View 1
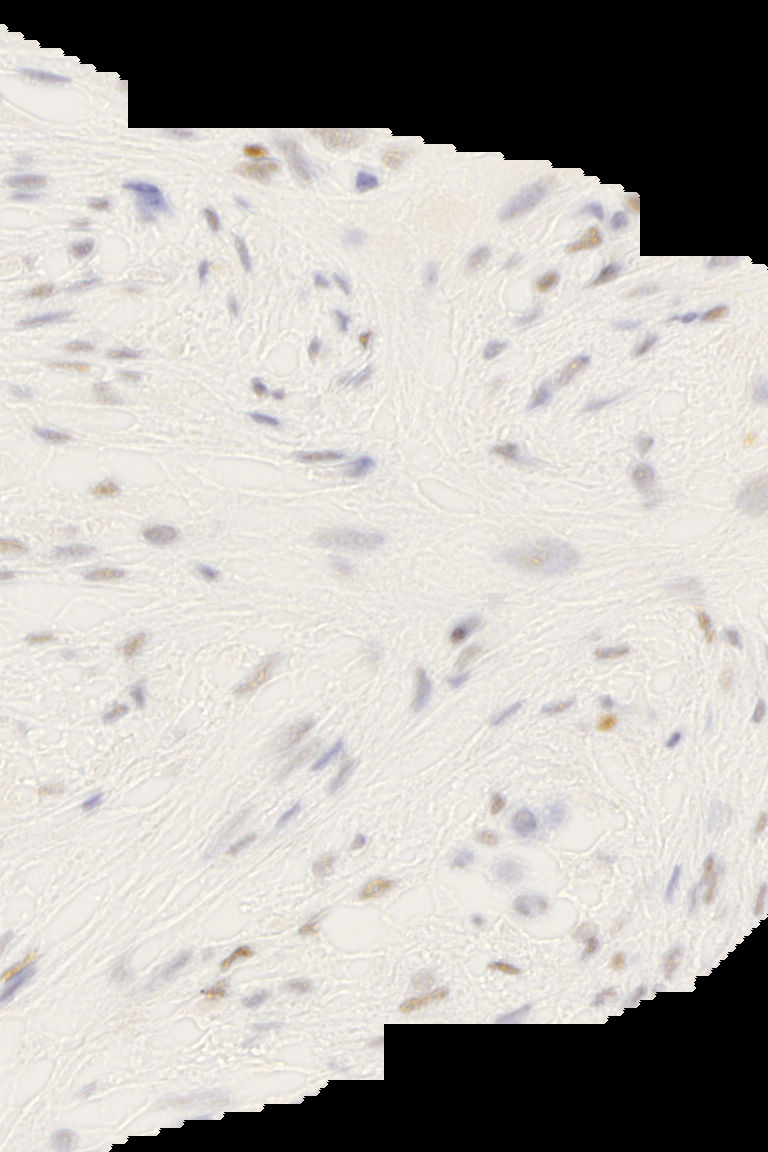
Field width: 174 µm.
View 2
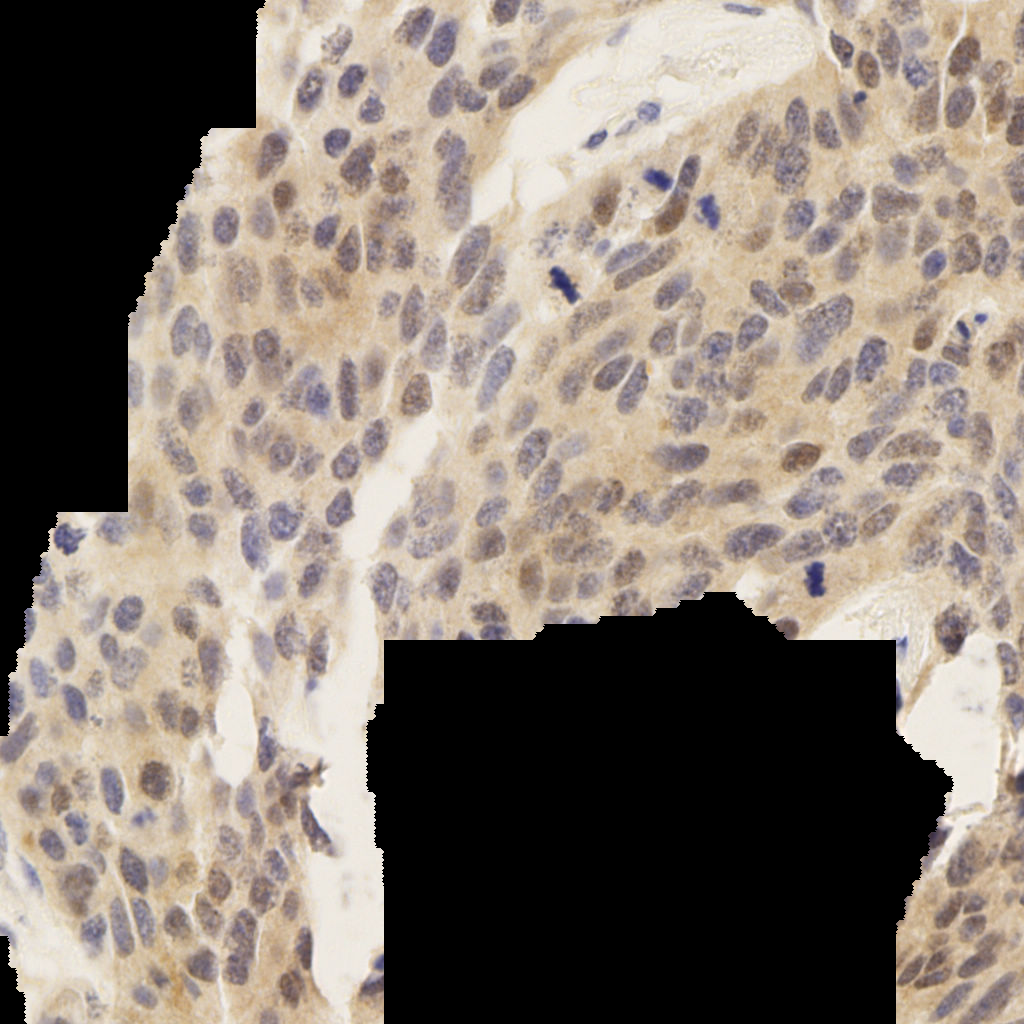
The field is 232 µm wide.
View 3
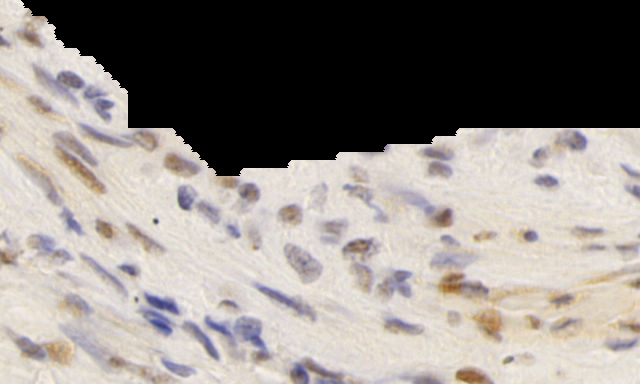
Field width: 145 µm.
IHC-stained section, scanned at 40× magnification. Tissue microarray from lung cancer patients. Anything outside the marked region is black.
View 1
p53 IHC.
Predominantly stromal tissue.
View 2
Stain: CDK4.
This field shows tumor tissue.
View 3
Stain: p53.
The region was marked as stromal tissue.